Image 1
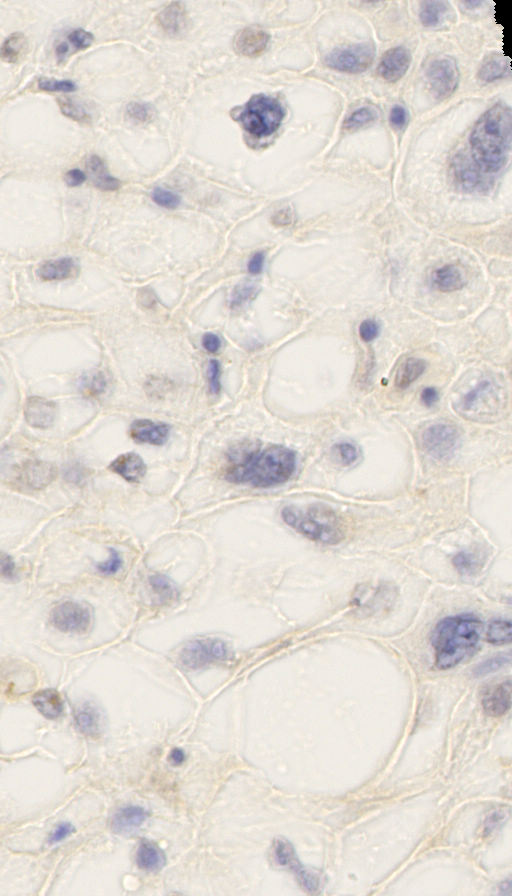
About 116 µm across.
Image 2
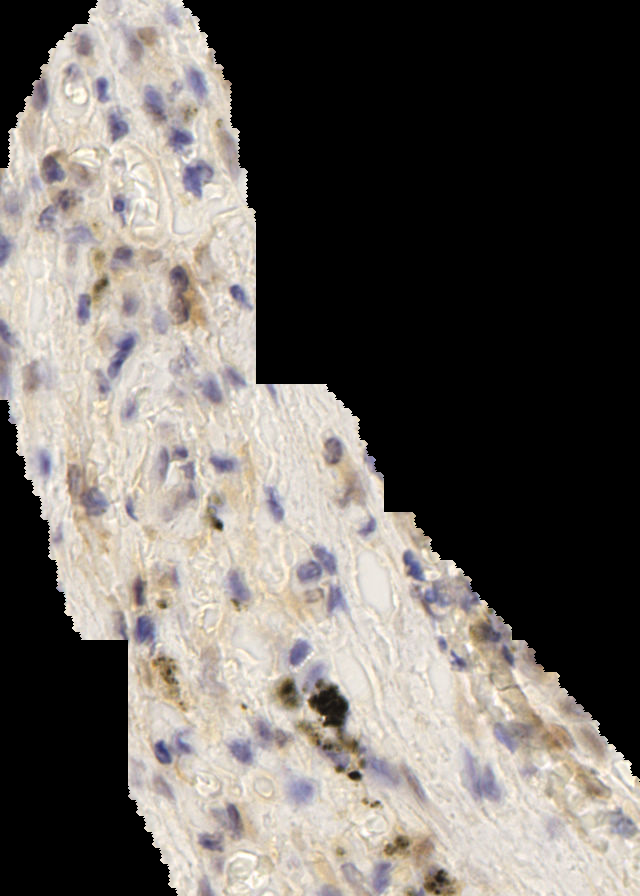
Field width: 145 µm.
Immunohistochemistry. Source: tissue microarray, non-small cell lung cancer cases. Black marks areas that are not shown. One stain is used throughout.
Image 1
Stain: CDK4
Tissue: tumor
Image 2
Tissue: stroma